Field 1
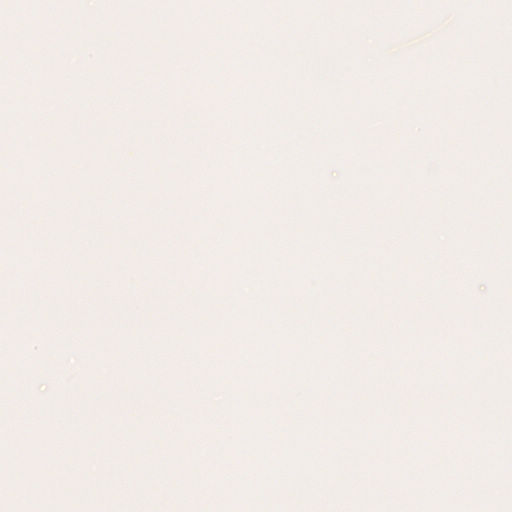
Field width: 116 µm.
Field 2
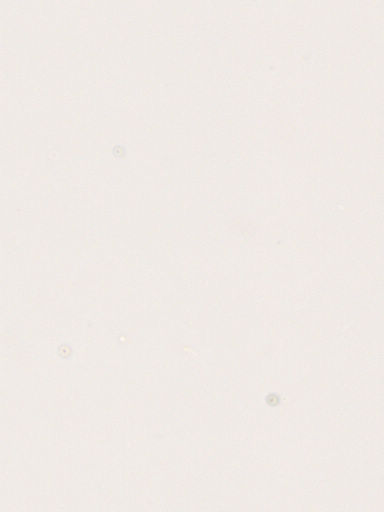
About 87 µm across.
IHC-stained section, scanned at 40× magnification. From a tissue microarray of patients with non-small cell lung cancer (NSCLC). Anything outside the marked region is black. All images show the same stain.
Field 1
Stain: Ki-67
Tissue: background
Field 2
Tissue: background